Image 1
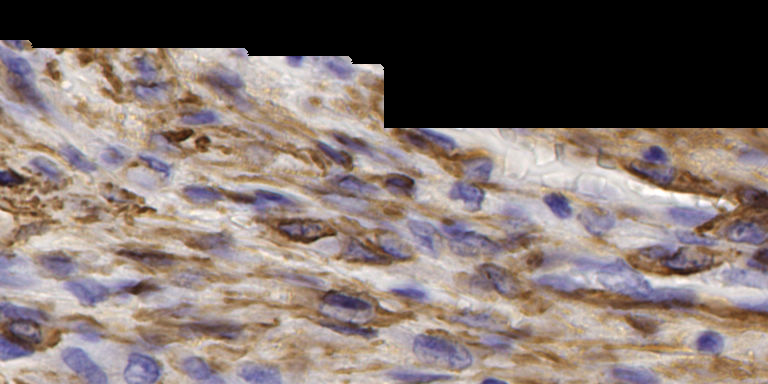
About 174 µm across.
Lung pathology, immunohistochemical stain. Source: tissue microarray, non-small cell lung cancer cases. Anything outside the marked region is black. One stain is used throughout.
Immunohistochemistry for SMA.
This field shows stromal tissue.
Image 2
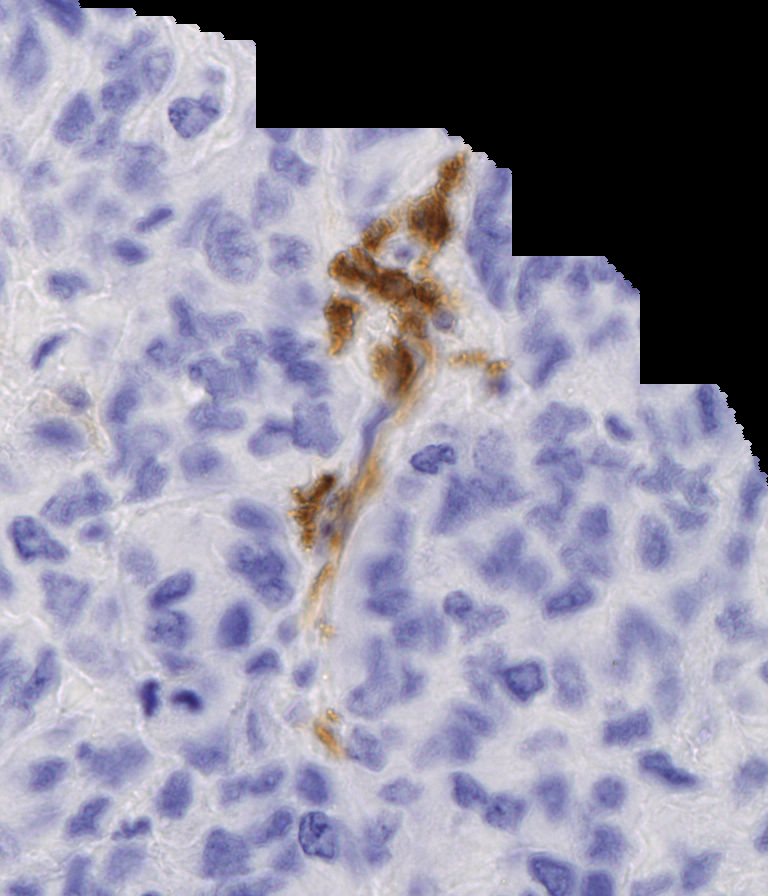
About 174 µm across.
Tumor cells.
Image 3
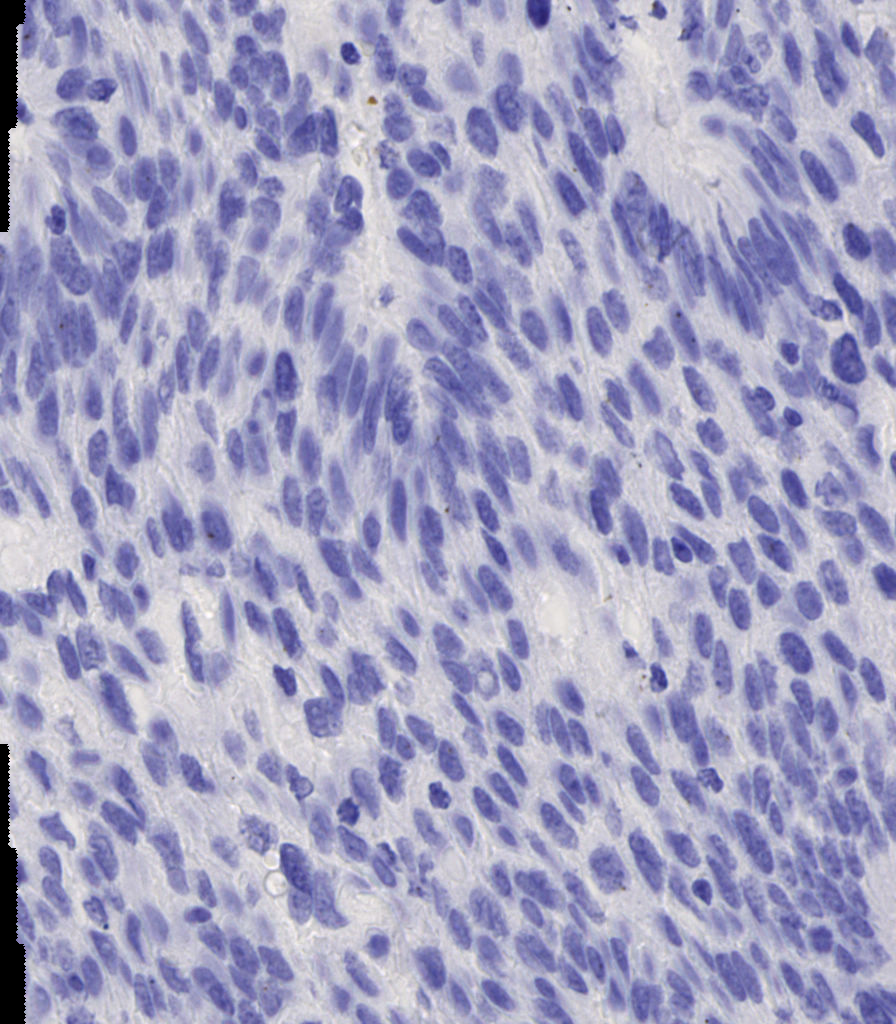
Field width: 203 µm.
The field consists mainly of tumor cells.